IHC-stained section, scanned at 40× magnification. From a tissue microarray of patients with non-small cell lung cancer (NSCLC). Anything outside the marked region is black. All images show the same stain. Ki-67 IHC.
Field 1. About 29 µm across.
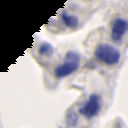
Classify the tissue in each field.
Alveoli.
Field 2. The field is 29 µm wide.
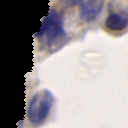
Alveoli.